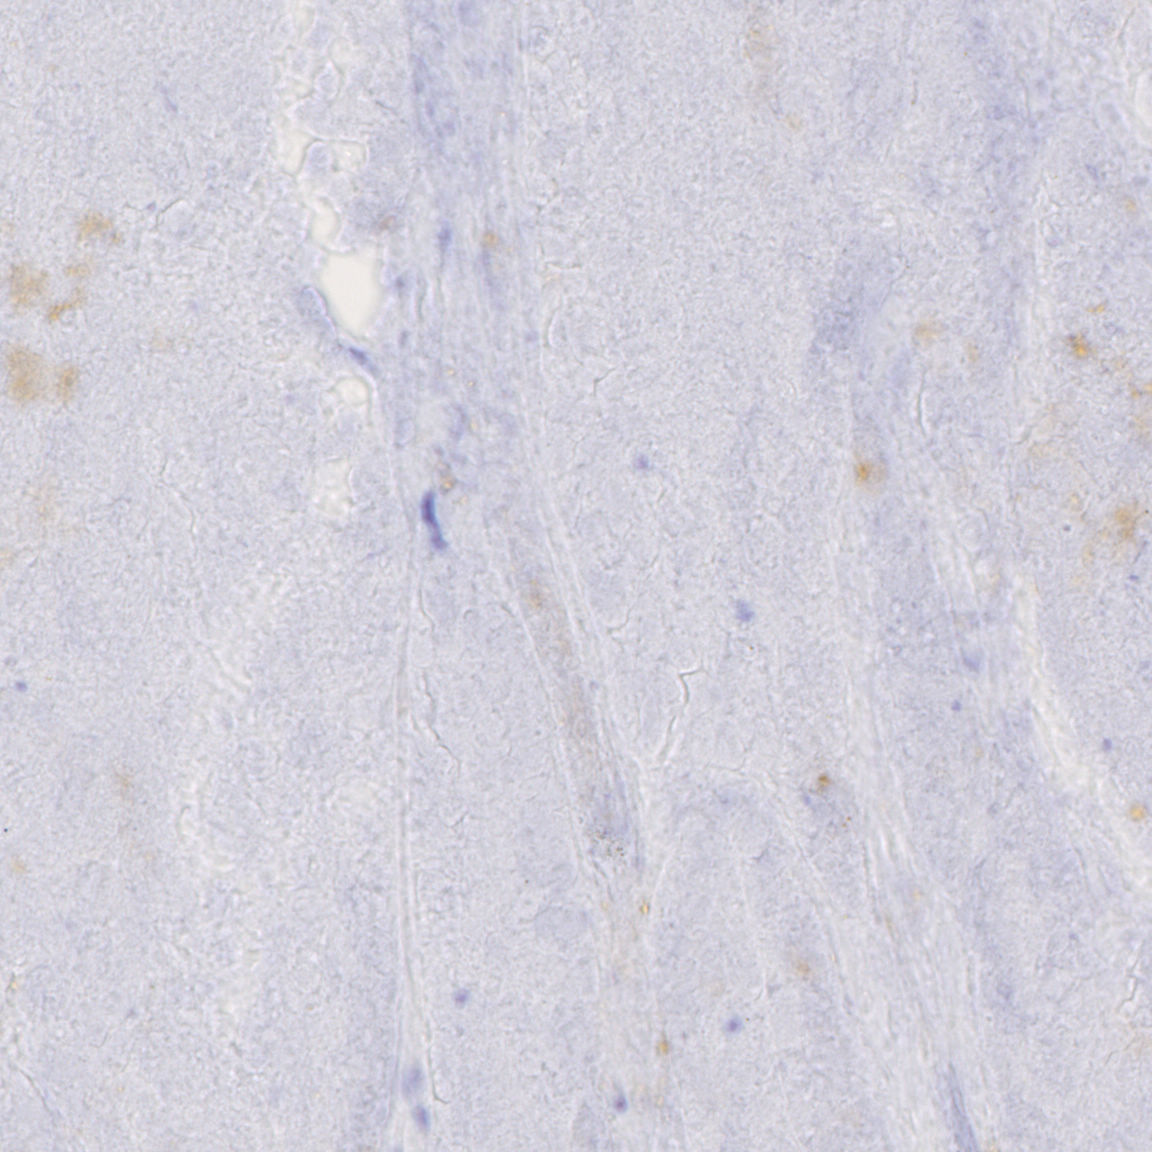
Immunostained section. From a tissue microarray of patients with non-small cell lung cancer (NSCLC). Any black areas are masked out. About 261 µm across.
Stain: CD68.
The field consists mainly of necrotic tissue.